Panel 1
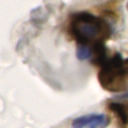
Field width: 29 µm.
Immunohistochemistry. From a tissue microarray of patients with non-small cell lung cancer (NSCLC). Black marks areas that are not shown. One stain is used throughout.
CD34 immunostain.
Tissue type: alveolar tissue.
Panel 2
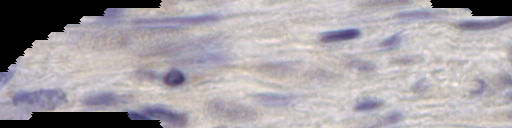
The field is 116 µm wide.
The region was marked as stromal tissue.
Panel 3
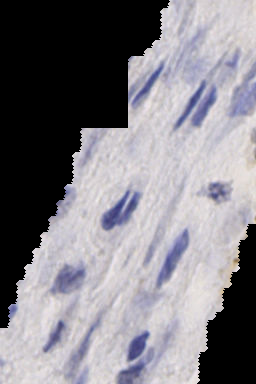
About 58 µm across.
The field consists mainly of stromal tissue.